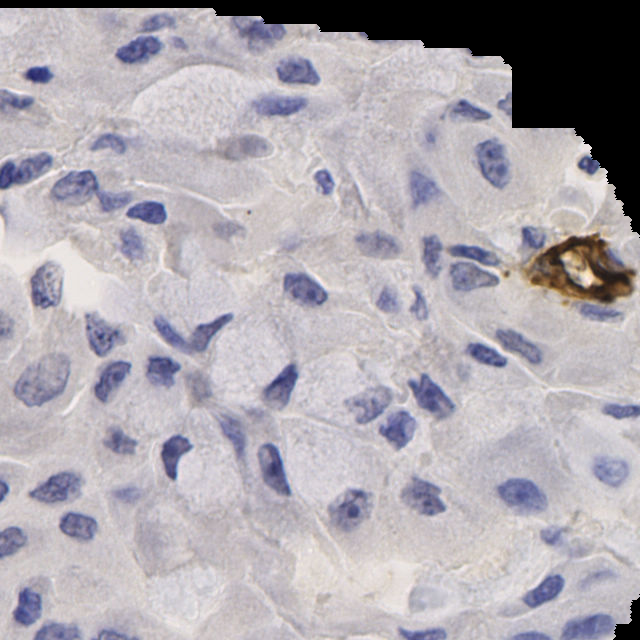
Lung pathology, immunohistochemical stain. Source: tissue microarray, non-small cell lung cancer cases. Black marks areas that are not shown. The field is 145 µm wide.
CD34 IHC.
Predominantly tumor.